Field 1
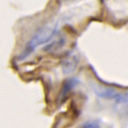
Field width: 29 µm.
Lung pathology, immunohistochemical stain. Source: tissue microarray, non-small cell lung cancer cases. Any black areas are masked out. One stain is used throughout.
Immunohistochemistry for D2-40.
The field consists mainly of alveolar tissue.
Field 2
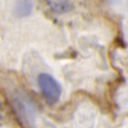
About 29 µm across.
The region was marked as alveolar tissue.